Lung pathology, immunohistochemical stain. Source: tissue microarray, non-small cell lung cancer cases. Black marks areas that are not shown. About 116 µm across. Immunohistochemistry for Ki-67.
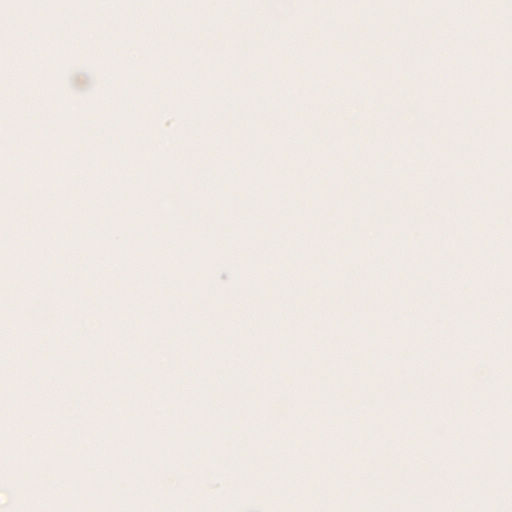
Labeled "background".